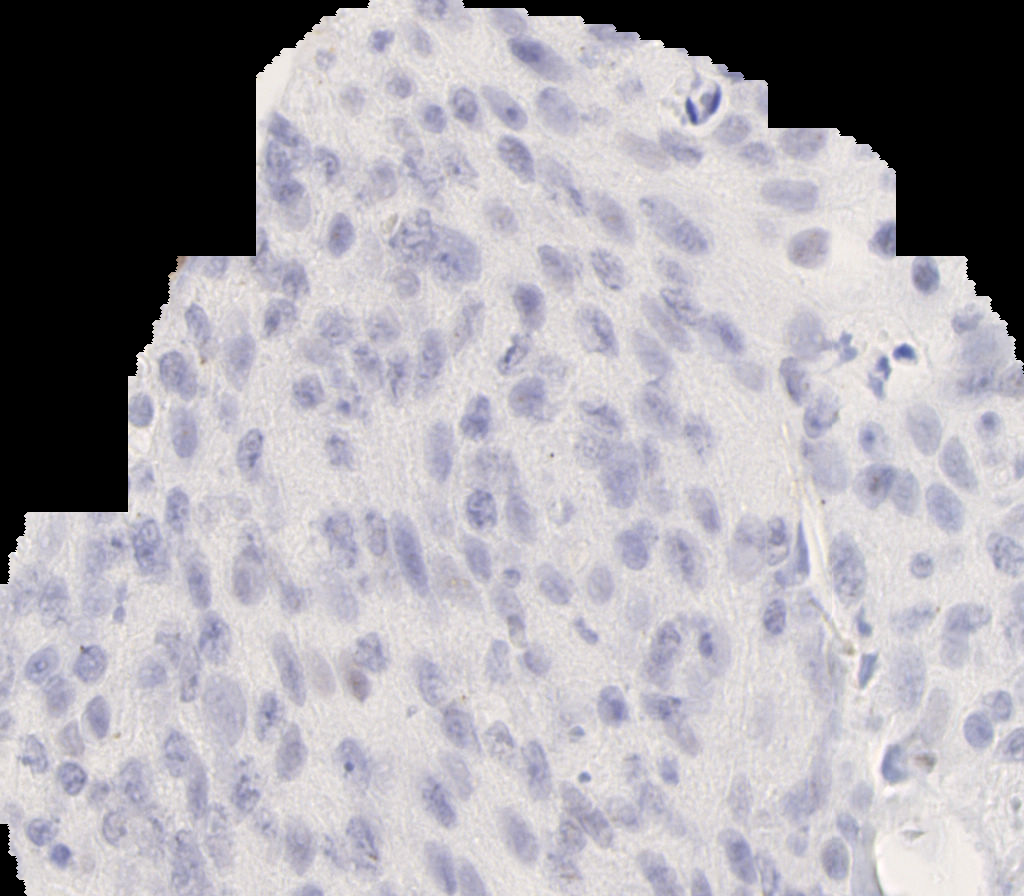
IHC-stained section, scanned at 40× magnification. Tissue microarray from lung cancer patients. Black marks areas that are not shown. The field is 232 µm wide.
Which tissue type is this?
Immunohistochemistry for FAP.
Tumor tissue.